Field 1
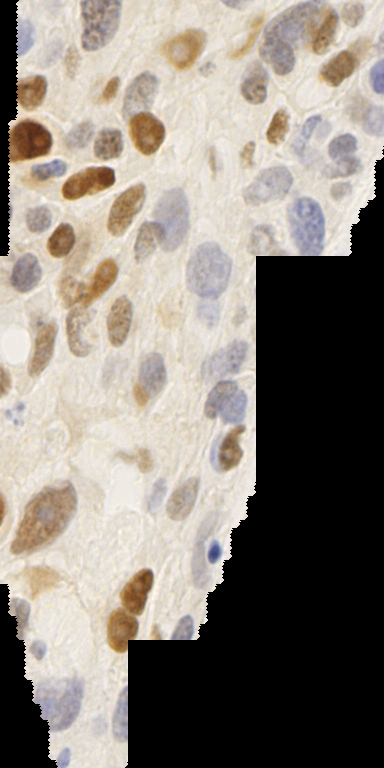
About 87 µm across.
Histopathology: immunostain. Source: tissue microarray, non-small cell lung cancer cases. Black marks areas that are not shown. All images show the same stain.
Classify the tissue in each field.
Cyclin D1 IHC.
Tumor tissue.
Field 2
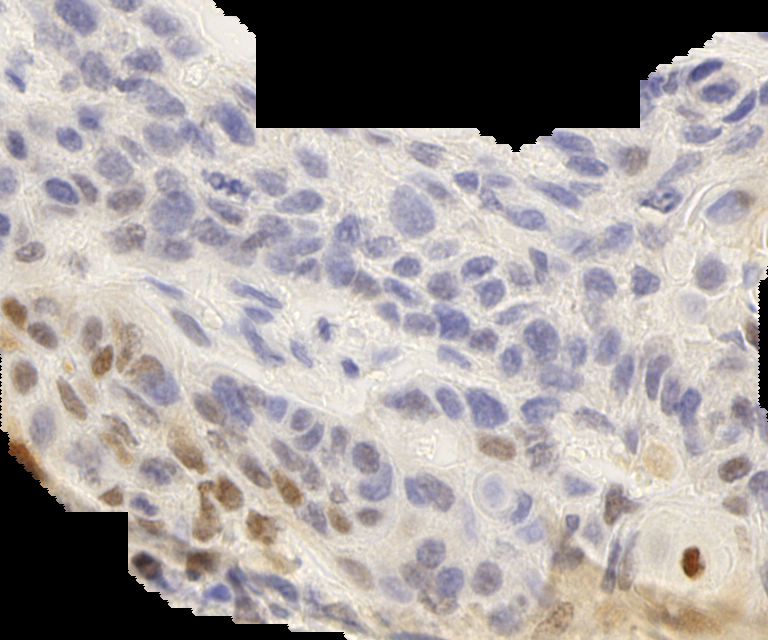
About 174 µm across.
Tumor tissue.